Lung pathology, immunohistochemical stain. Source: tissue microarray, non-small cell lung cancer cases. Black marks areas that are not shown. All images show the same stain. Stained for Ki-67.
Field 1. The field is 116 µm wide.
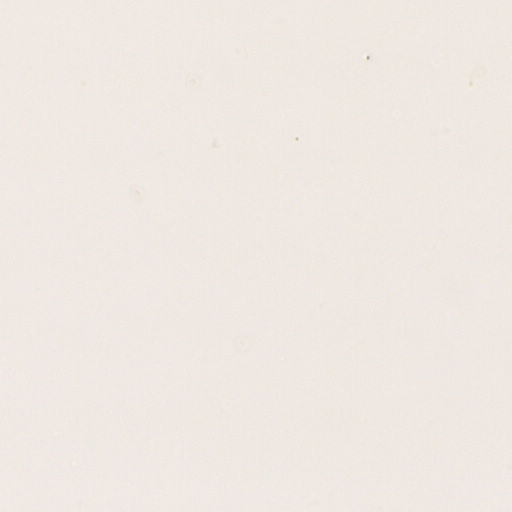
Tissue: background
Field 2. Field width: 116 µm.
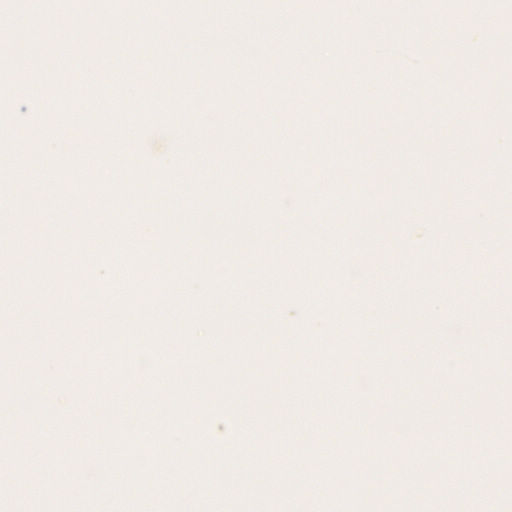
Tissue: background
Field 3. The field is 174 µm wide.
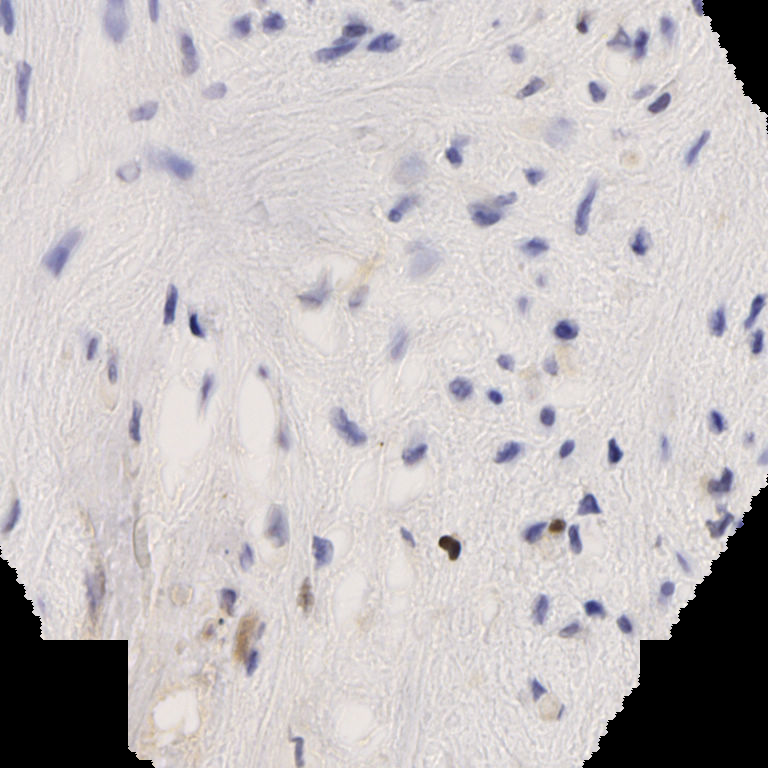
Tissue: stroma
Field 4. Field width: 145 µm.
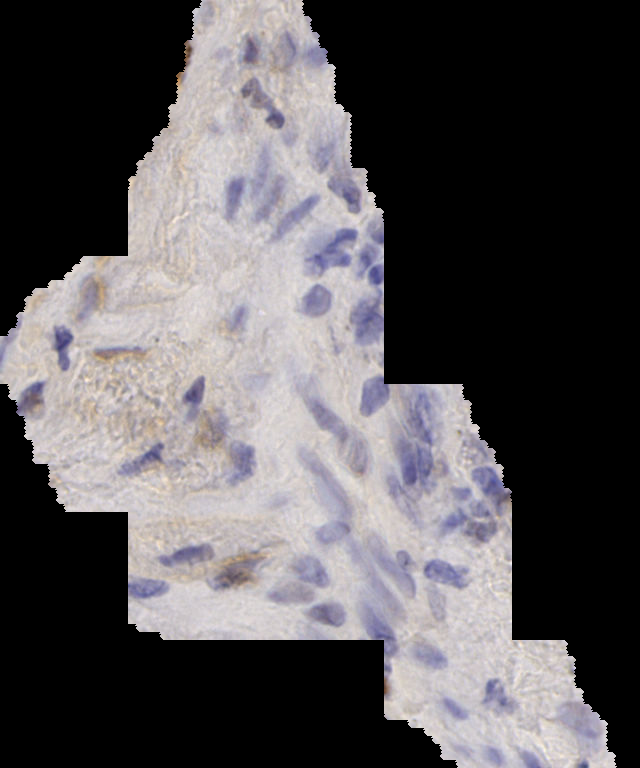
Tissue: stroma